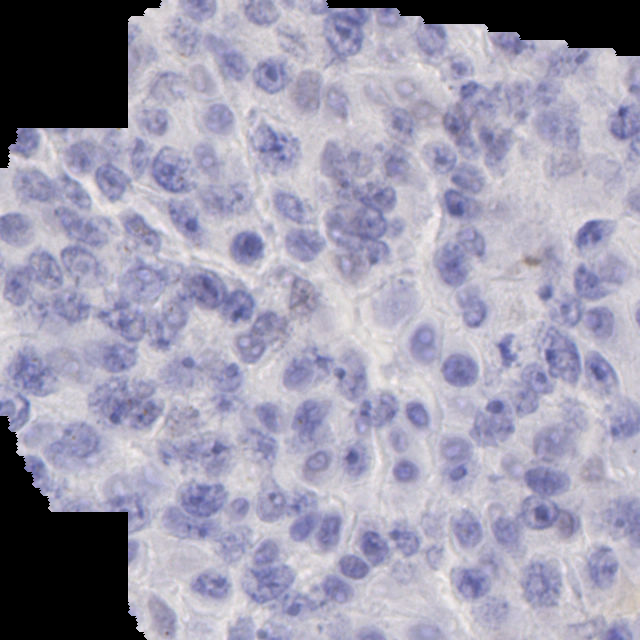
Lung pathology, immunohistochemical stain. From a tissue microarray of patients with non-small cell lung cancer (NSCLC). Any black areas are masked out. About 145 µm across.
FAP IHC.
The region was marked as tumor tissue.